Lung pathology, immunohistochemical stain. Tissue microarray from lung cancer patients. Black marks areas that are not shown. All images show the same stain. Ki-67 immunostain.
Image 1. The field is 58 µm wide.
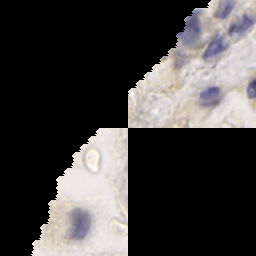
{"tissue": "alveoli"}
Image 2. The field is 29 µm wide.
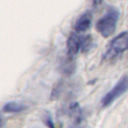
{"tissue": "alveoli"}
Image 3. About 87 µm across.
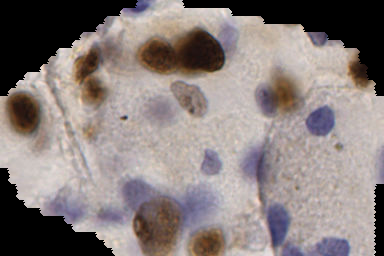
{"tissue": "tumor"}